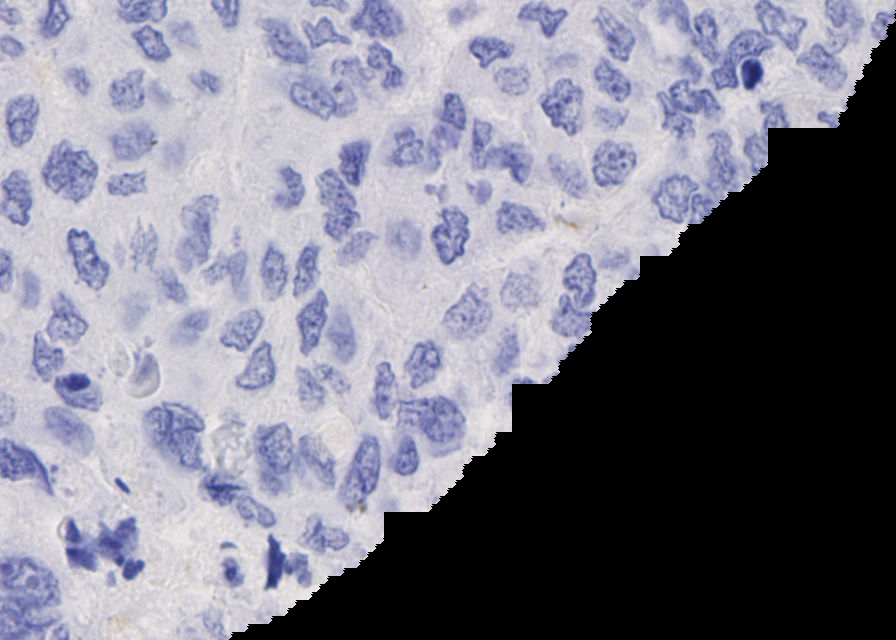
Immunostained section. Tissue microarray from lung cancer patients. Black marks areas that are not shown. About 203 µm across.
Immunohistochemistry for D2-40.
Tissue type: tumor cells.